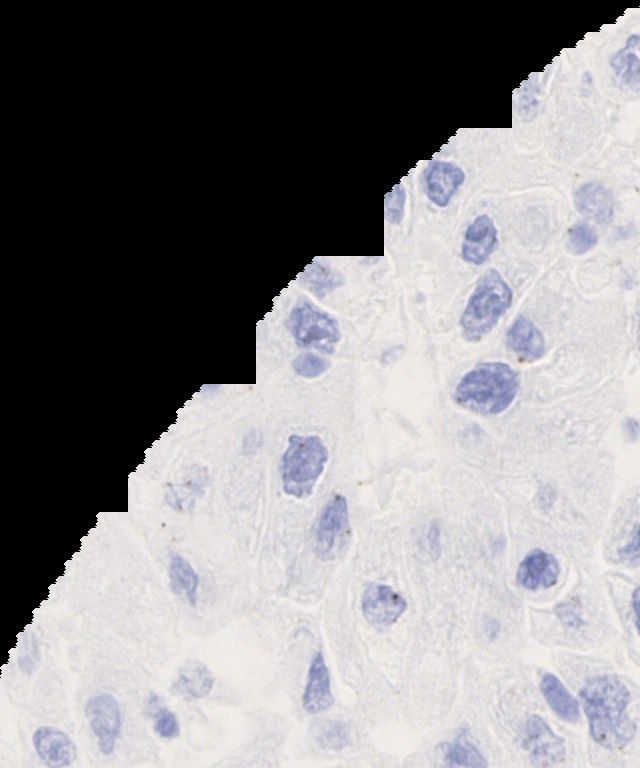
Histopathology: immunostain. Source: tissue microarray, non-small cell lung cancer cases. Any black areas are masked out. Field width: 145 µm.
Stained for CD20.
Tumor cells.